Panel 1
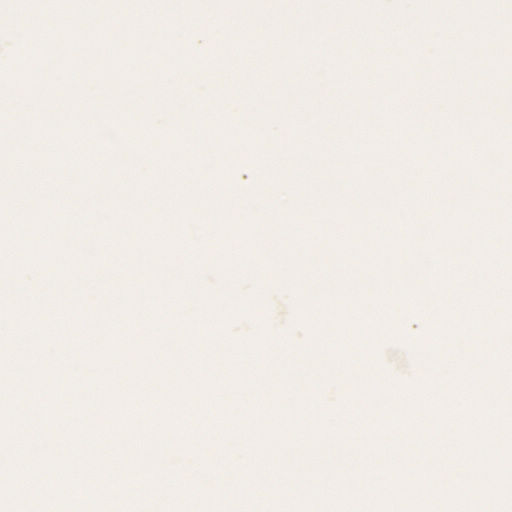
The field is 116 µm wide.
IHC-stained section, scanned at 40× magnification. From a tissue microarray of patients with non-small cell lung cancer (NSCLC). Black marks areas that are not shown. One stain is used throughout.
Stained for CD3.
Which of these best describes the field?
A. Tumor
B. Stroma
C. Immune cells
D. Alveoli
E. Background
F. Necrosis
E. Background
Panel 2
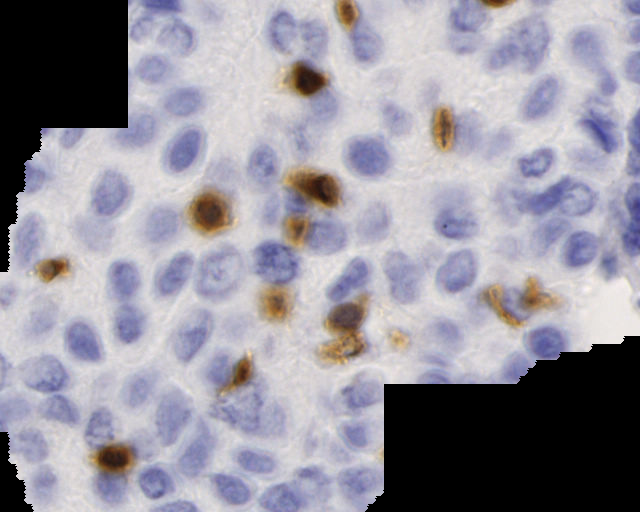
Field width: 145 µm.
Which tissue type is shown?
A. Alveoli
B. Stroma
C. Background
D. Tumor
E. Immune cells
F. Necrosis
D. Tumor